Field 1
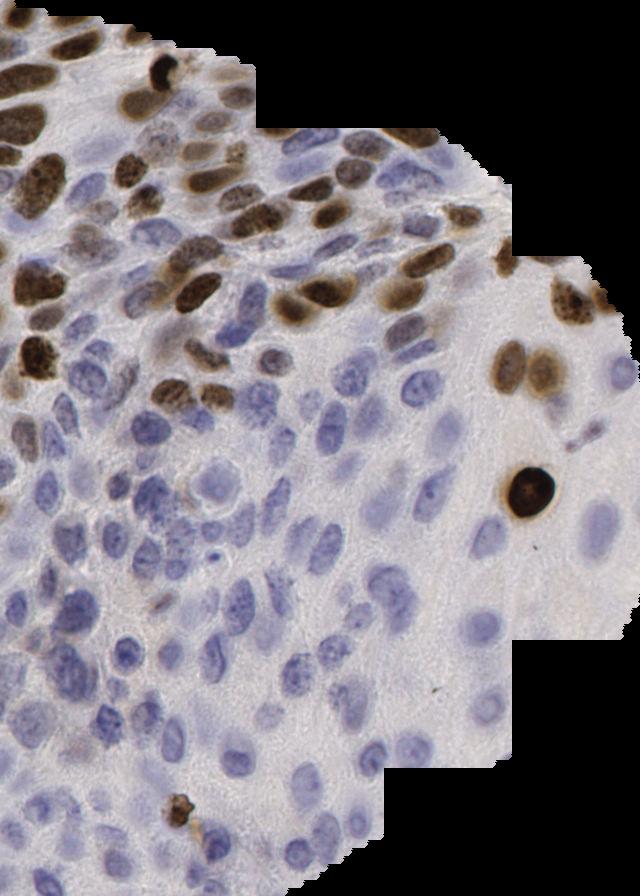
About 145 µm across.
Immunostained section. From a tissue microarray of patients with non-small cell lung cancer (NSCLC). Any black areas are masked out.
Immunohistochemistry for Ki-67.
Tissue type: tumor tissue.
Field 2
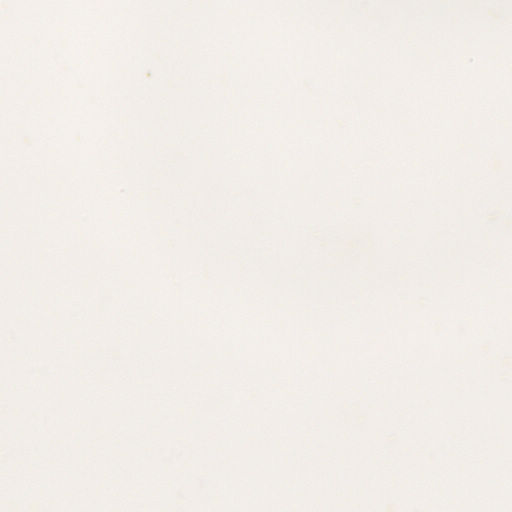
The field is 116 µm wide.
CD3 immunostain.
Labeled "background".
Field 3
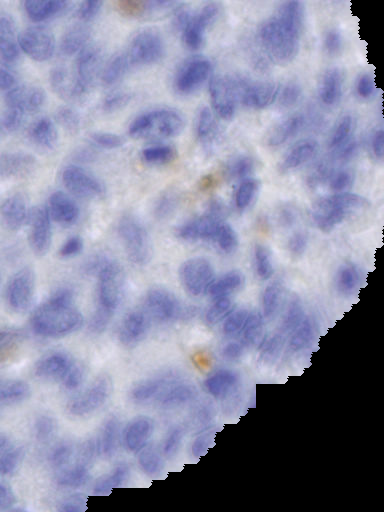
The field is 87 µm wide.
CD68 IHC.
The region was marked as tumor tissue.